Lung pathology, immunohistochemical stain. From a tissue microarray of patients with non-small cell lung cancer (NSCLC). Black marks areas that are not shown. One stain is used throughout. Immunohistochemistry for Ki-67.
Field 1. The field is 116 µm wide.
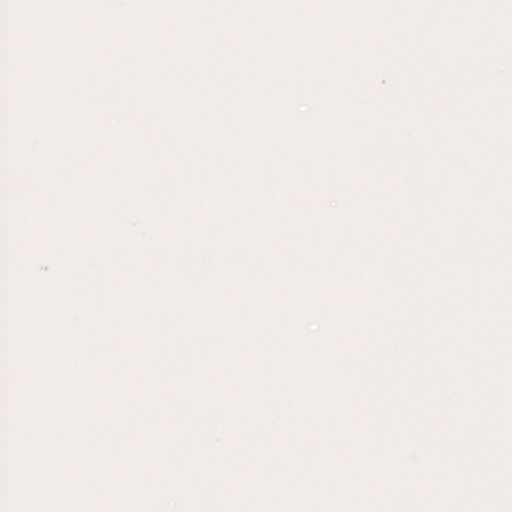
Background.
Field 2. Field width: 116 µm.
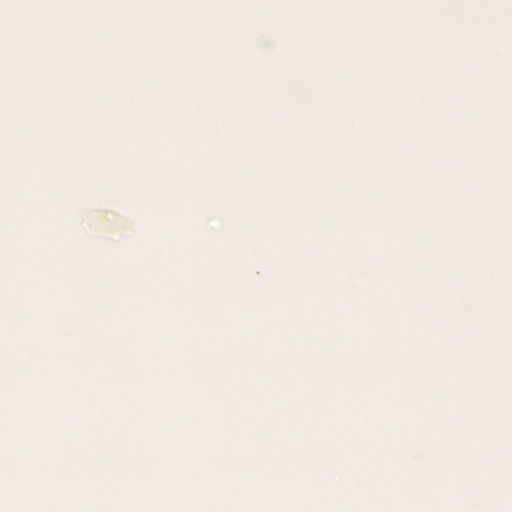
Background.
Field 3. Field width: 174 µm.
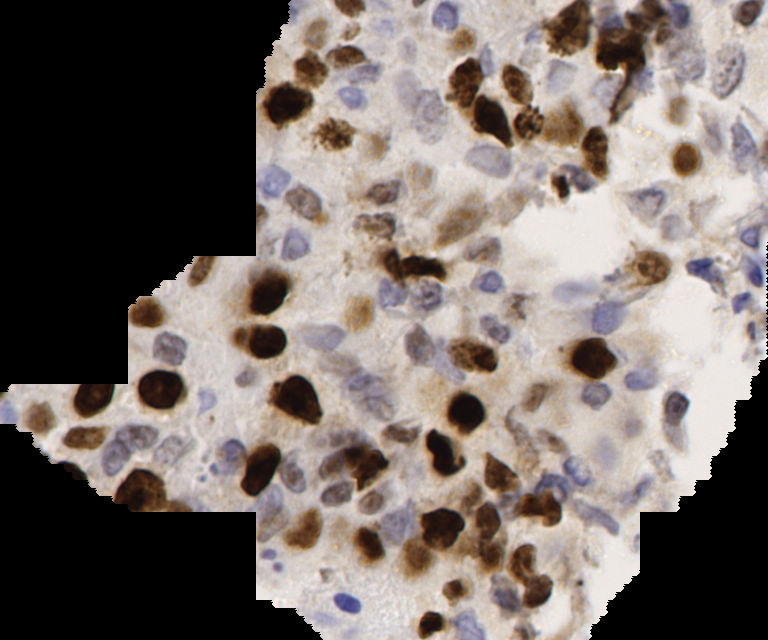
Predominantly tumor tissue.